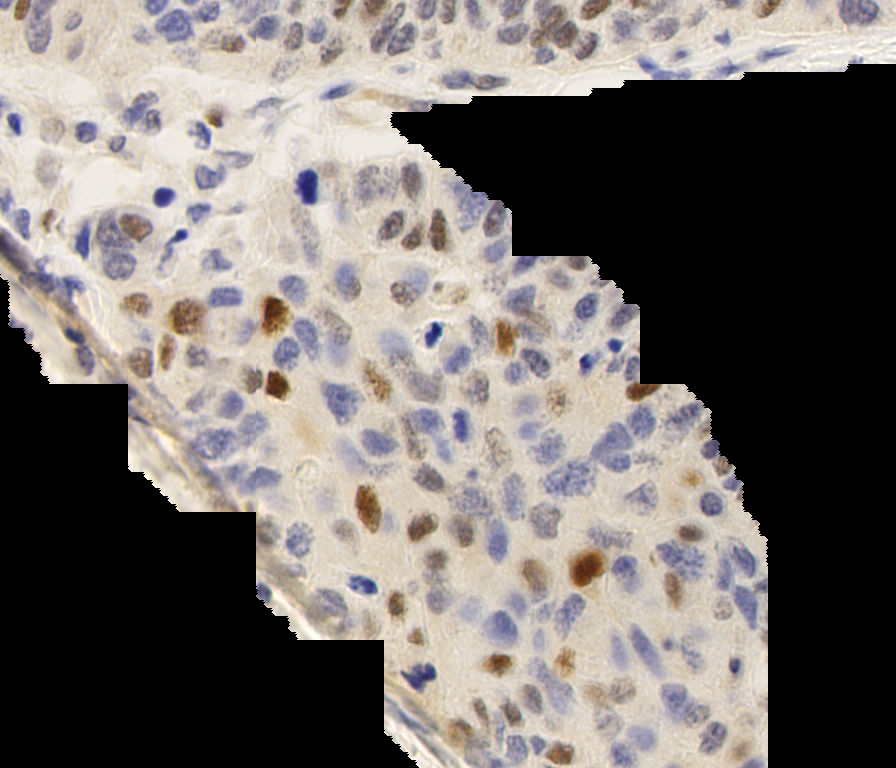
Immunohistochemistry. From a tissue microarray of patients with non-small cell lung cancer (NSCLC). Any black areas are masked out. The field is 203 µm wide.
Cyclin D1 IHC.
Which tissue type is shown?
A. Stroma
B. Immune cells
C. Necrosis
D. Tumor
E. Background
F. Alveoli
D. Tumor